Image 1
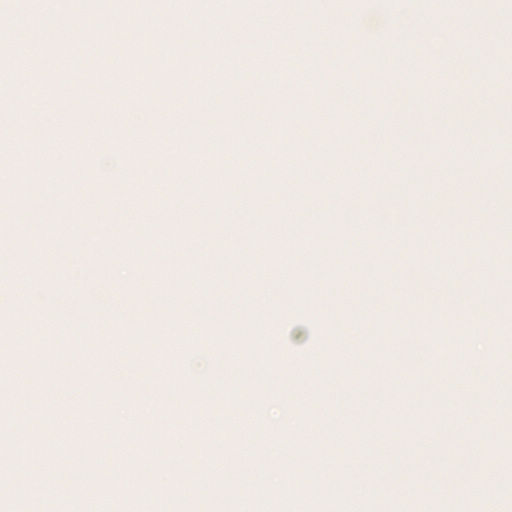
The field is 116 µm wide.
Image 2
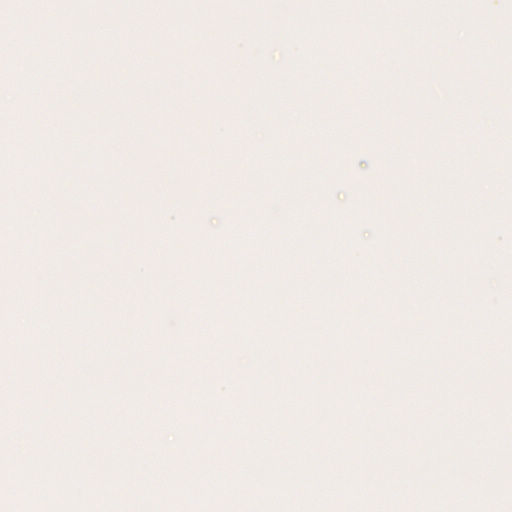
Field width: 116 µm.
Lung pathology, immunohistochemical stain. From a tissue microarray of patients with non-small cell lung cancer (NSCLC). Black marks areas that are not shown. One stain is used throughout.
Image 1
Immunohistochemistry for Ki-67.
Background.
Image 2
Tissue type: background.